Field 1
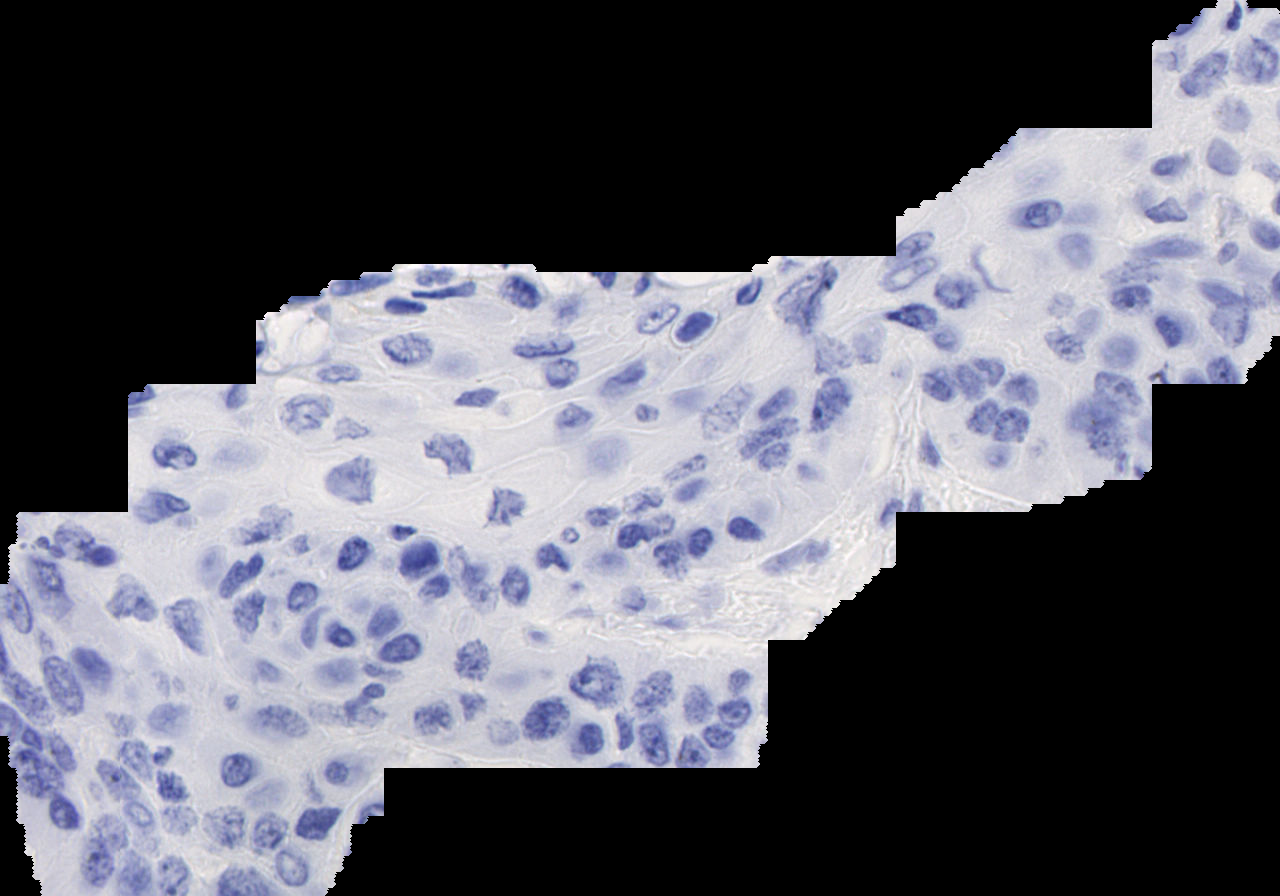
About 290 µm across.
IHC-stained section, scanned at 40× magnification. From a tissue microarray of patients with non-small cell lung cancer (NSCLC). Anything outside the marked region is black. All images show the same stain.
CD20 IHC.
The field consists mainly of tumor.
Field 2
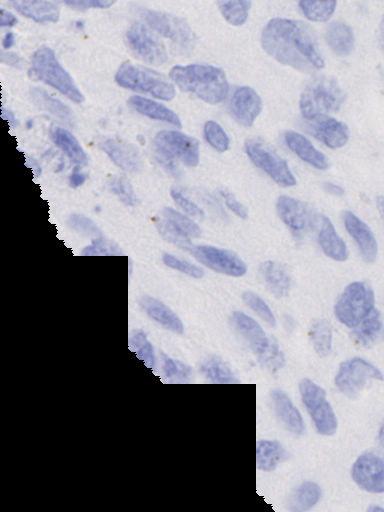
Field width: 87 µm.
Predominantly tumor.
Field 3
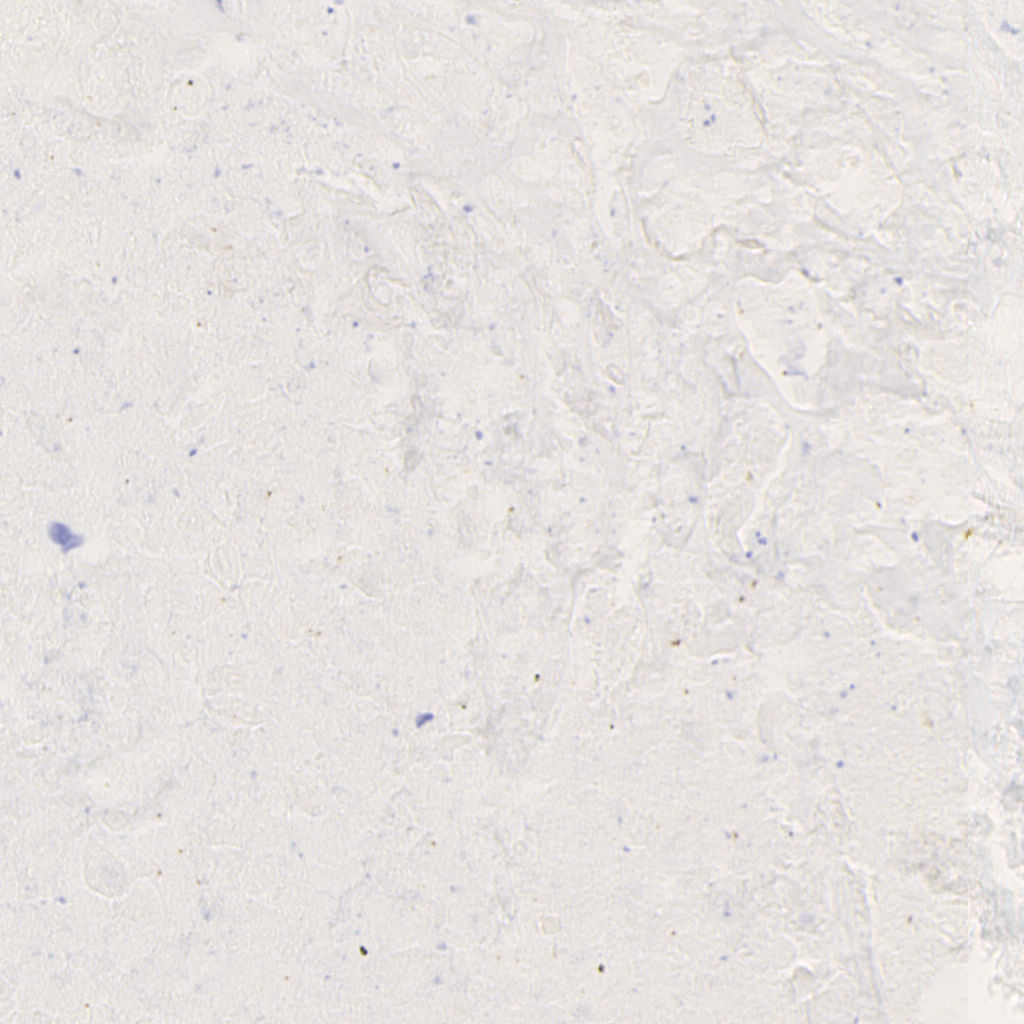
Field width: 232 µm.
This field shows necrosis.